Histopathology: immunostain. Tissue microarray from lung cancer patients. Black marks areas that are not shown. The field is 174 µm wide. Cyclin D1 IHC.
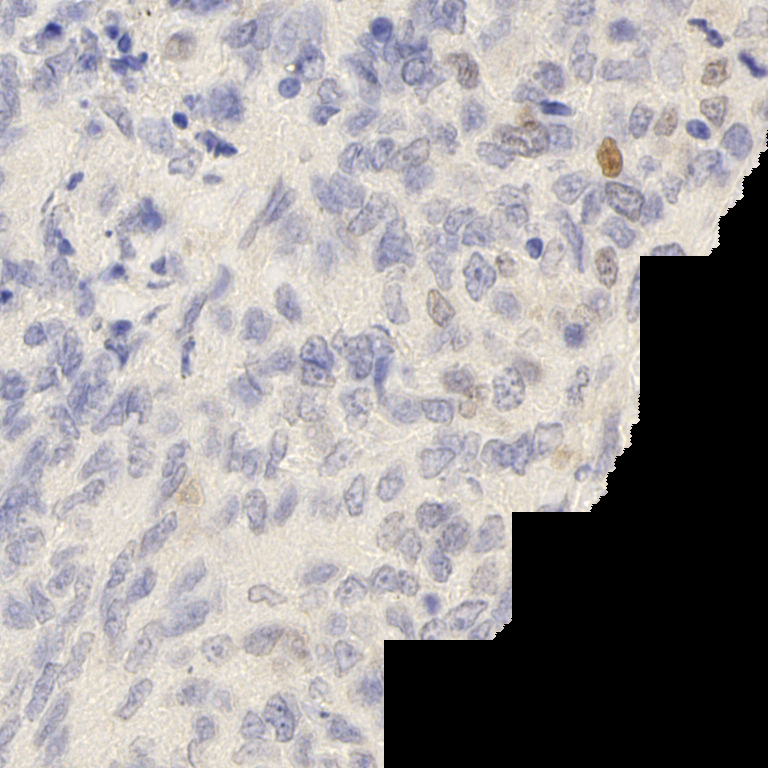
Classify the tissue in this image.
Tumor.